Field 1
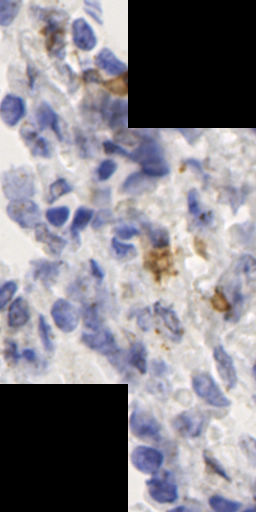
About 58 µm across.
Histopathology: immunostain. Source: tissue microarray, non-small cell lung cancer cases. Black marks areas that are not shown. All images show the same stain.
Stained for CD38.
Alveolar tissue.
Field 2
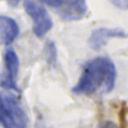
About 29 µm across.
This field shows alveolar tissue.